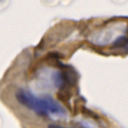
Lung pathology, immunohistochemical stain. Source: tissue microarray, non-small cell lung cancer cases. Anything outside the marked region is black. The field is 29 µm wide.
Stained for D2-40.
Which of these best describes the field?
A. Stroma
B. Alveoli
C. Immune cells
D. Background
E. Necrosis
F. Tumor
B. Alveoli